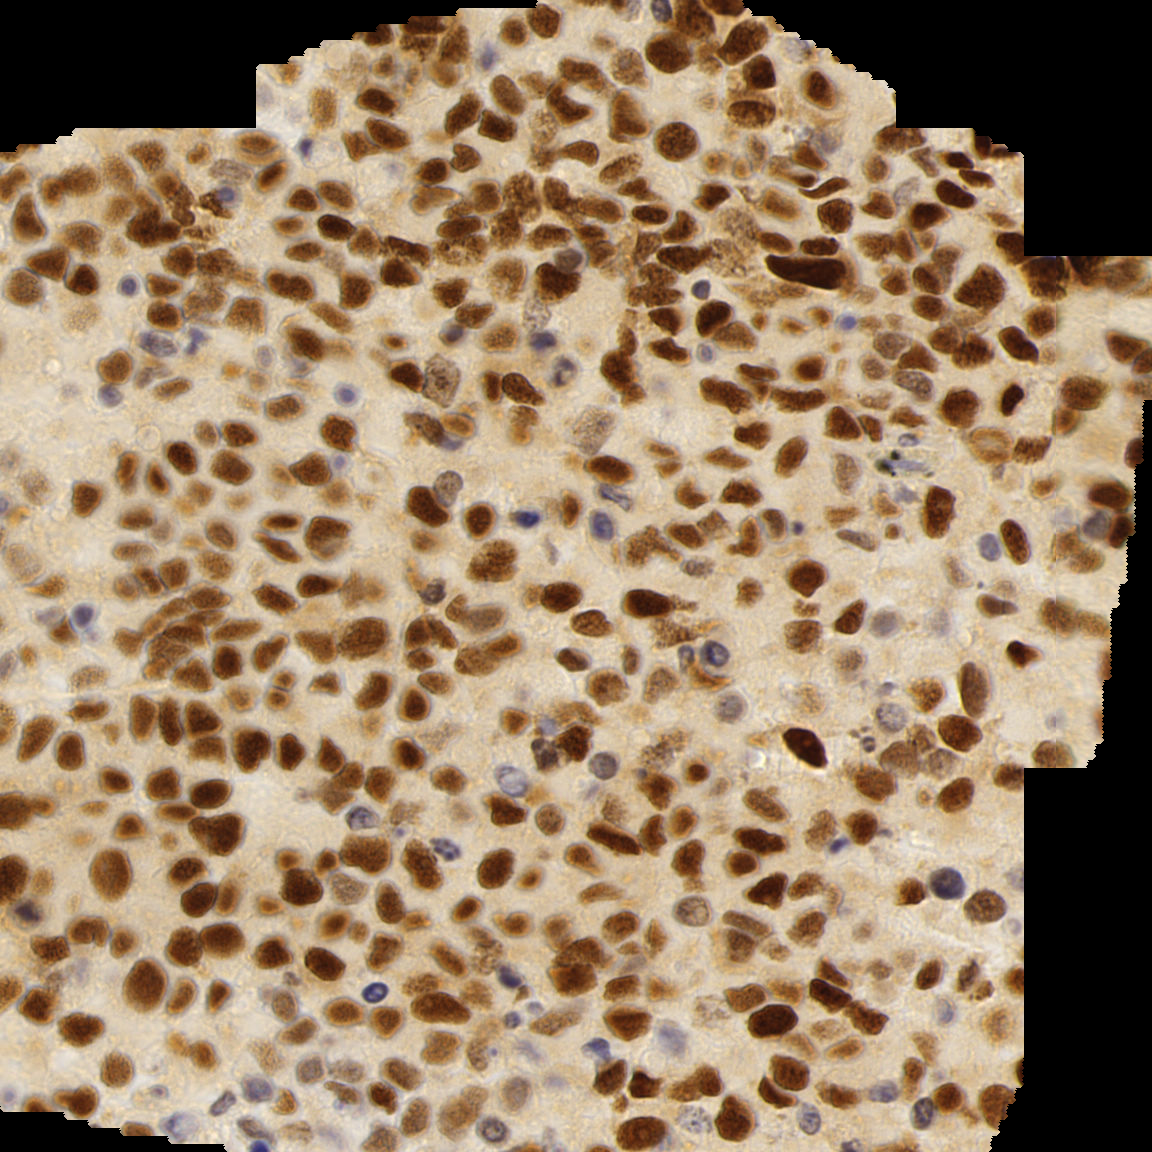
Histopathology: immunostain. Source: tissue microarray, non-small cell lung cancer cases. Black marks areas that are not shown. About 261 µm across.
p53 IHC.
Tissue type: tumor cells.